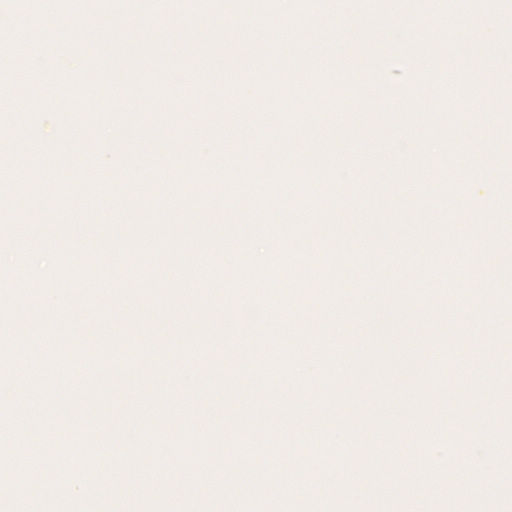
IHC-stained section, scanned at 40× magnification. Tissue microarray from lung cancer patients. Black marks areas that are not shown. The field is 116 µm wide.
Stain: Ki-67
Tissue: background